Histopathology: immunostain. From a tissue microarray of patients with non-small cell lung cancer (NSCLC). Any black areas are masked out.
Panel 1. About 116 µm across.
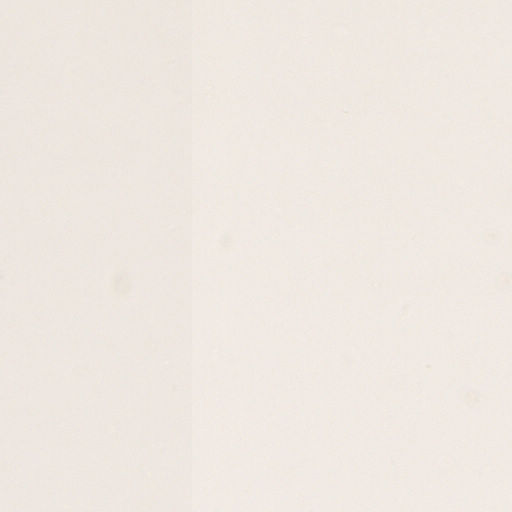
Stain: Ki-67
Tissue: background
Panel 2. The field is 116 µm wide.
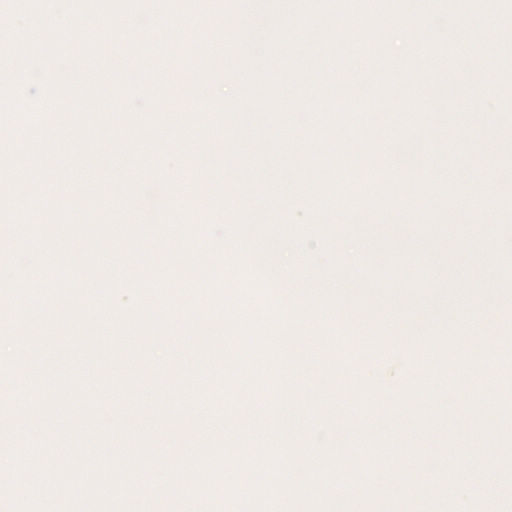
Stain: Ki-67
Tissue: background
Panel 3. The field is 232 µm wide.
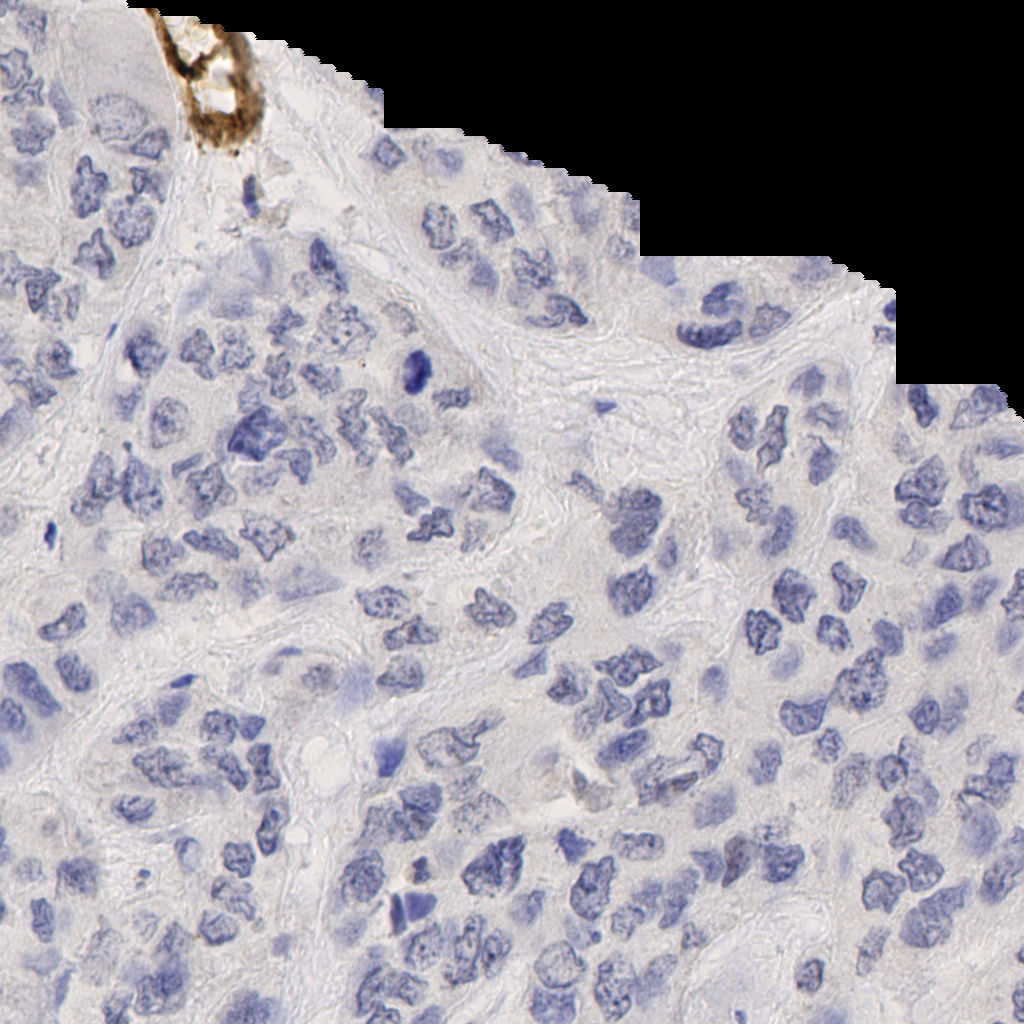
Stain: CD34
Tissue: tumor